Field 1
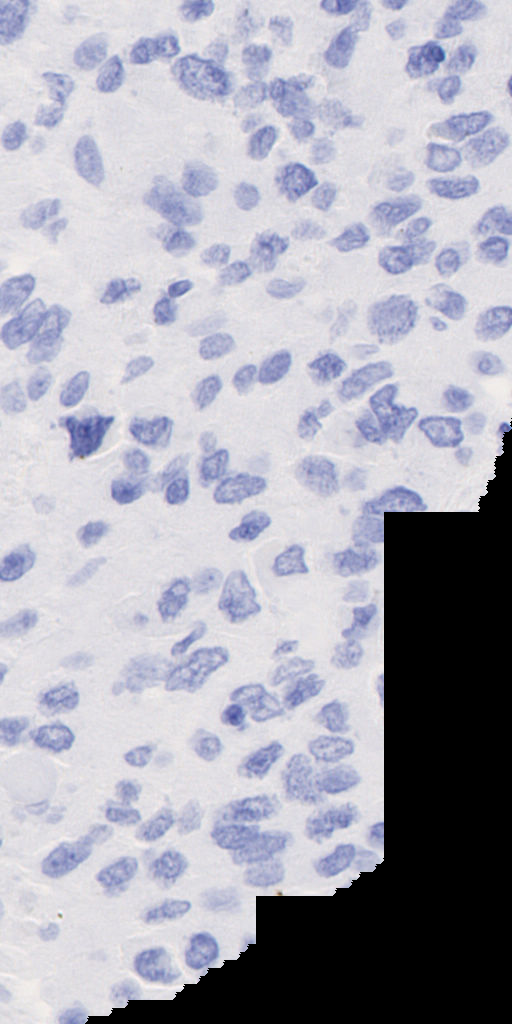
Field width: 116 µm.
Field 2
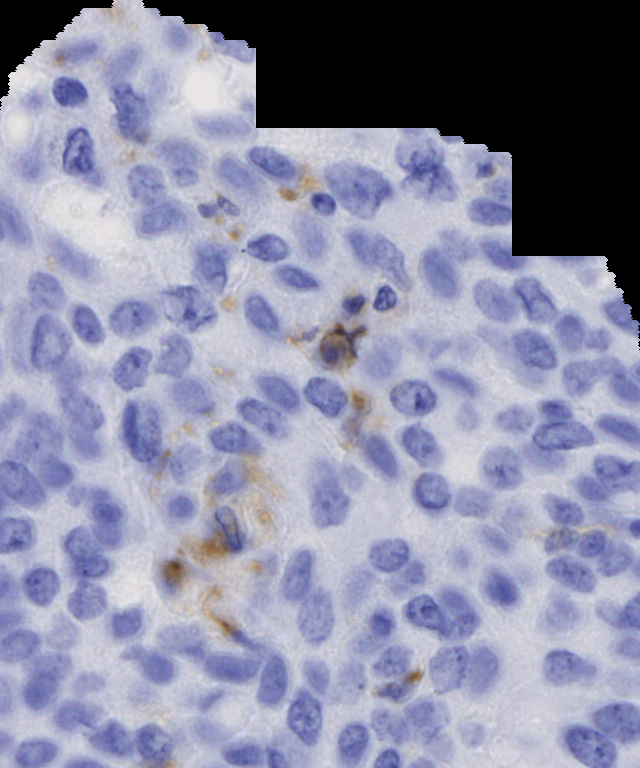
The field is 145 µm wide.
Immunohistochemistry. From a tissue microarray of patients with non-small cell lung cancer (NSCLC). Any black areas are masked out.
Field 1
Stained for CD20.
Predominantly tumor tissue.
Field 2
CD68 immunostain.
Predominantly tumor tissue.